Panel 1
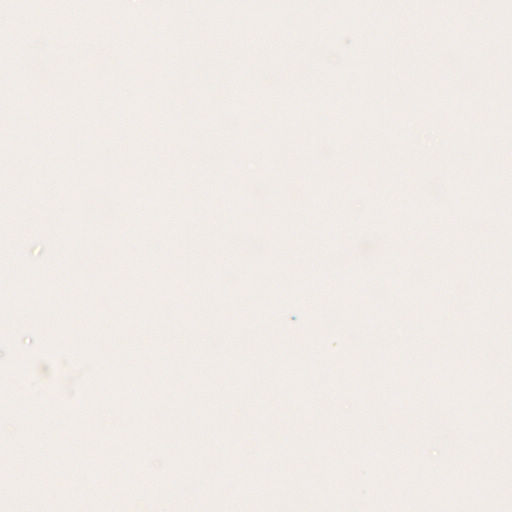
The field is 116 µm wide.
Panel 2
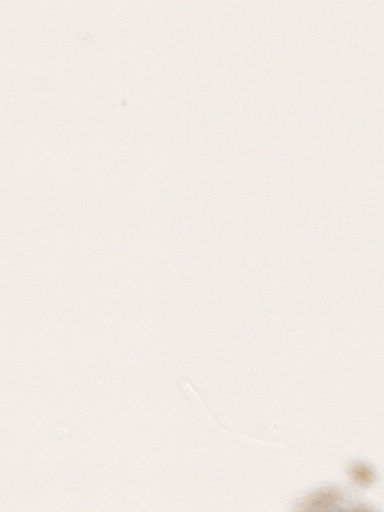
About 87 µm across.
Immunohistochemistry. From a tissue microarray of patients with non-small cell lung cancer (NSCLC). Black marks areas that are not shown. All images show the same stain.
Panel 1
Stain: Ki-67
Tissue: background
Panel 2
Tissue: background